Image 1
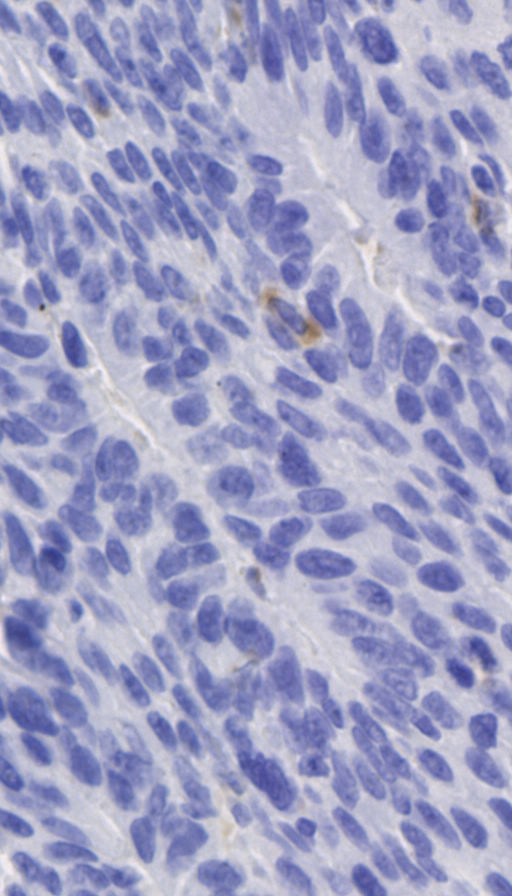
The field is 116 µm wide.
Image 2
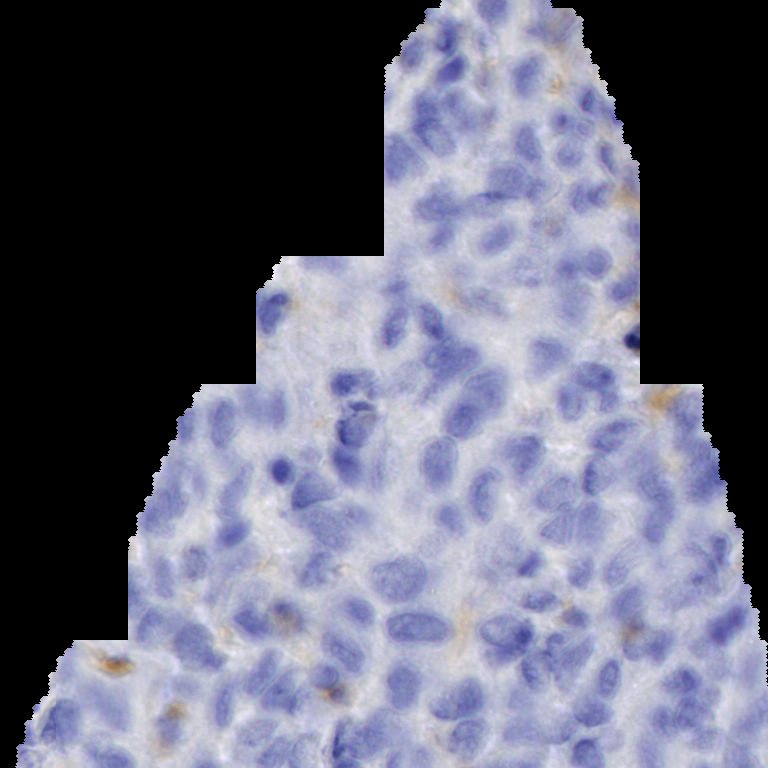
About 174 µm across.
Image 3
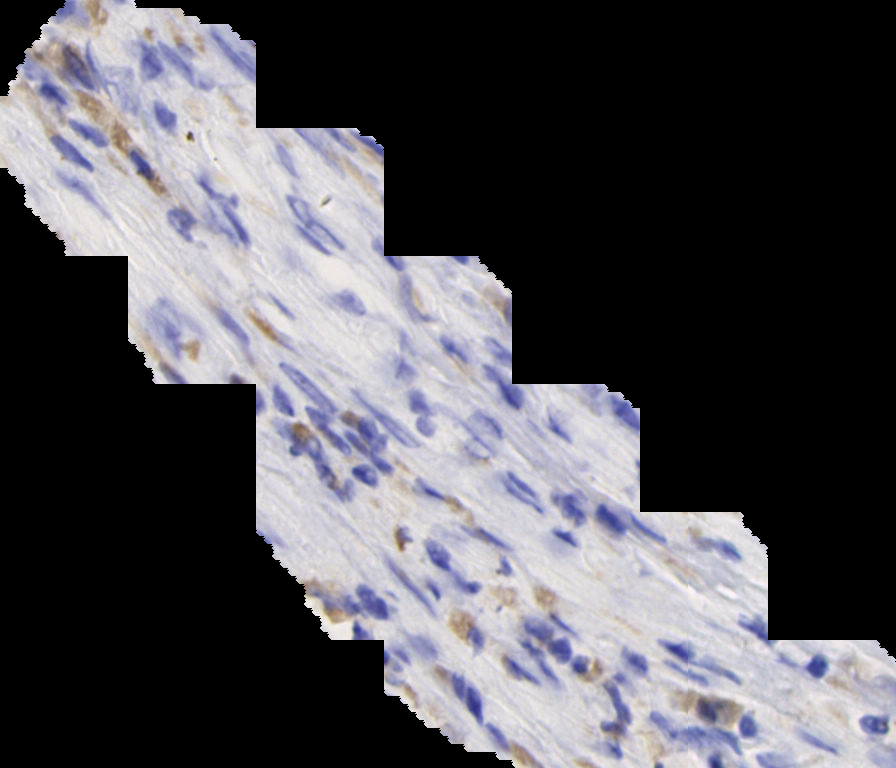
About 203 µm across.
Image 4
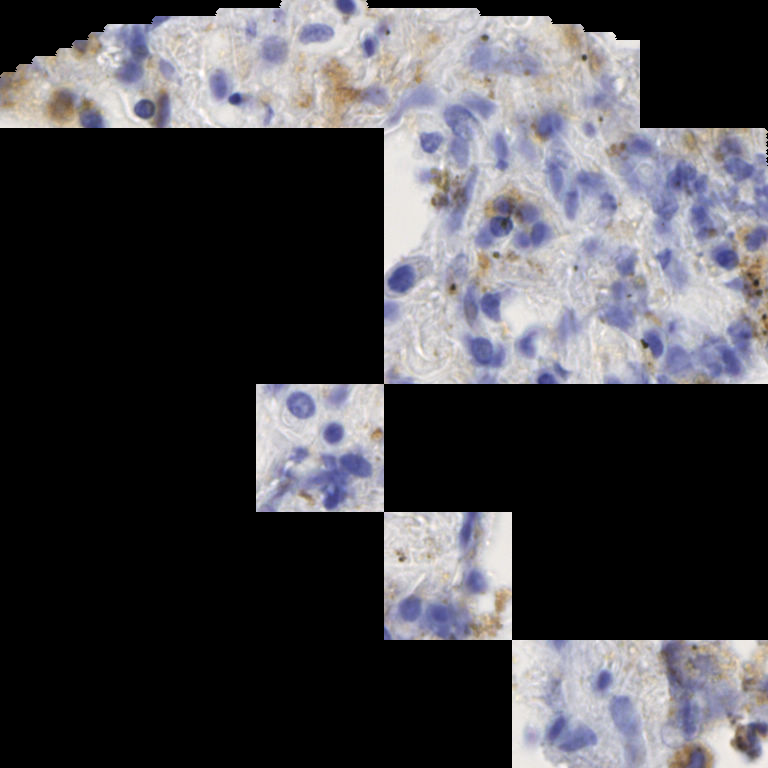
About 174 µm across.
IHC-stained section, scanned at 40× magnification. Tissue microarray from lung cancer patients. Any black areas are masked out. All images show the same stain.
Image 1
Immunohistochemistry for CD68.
{"tissue": "tumor"}
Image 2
{"tissue": "tumor"}
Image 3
{"tissue": "stroma"}
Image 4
{"tissue": "alveoli"}